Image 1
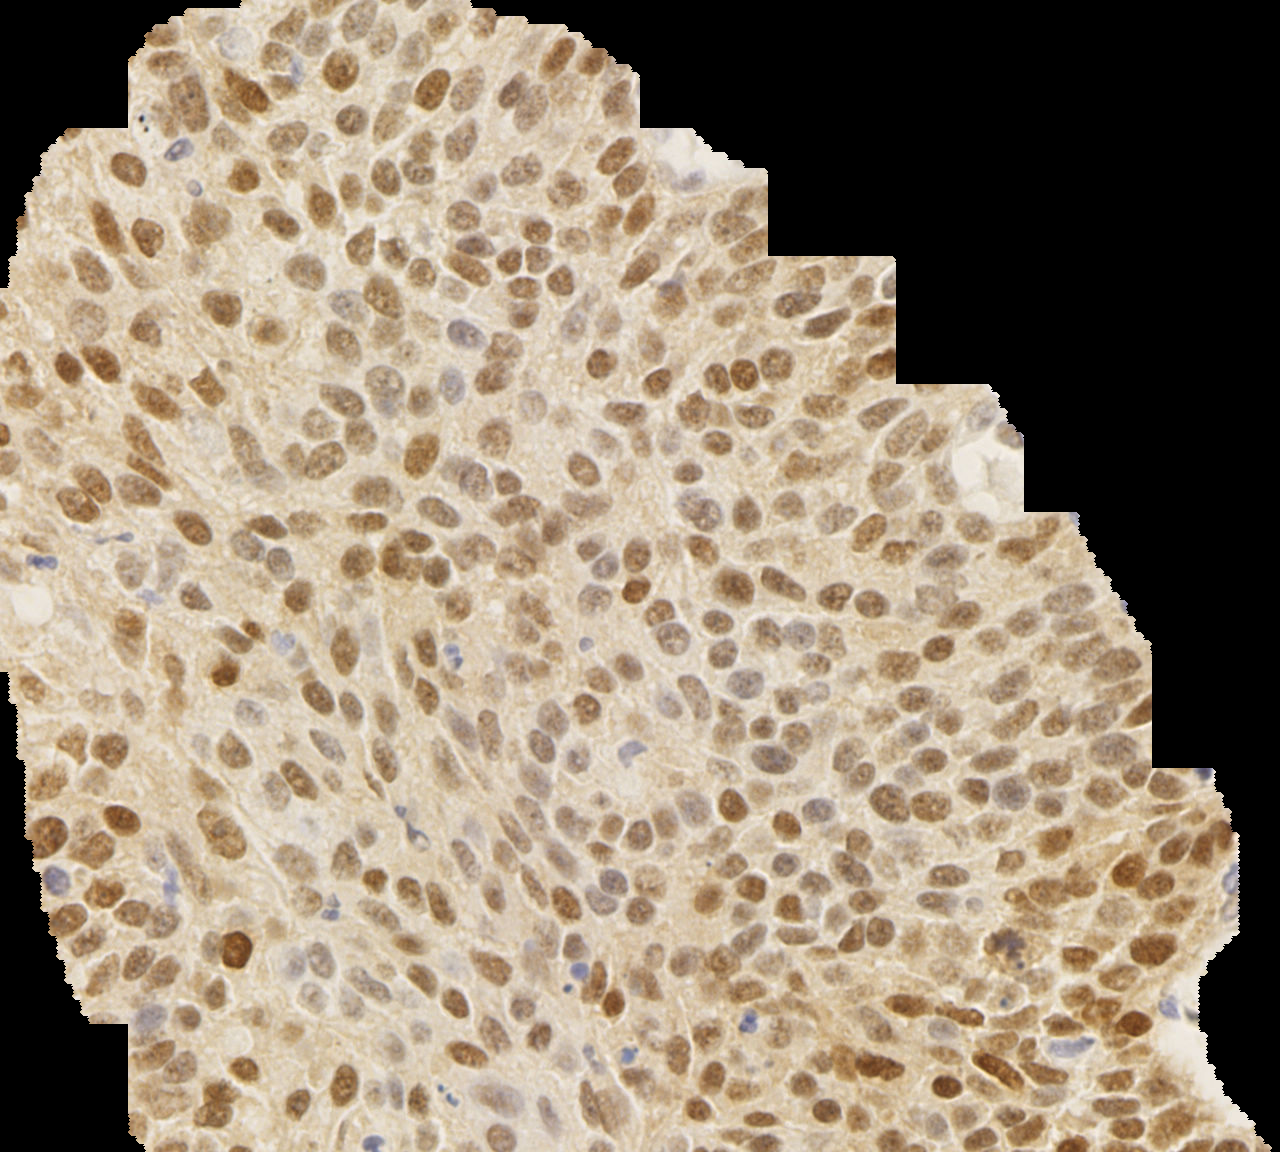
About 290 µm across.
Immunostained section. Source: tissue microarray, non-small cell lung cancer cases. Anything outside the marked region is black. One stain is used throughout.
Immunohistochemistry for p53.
Tissue type: tumor cells.
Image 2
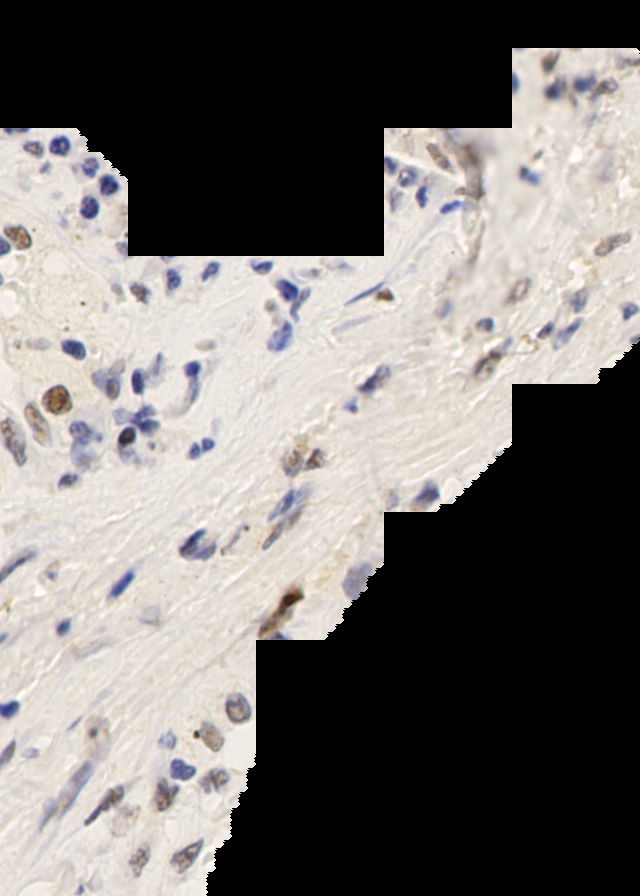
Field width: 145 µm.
The field consists mainly of stroma.
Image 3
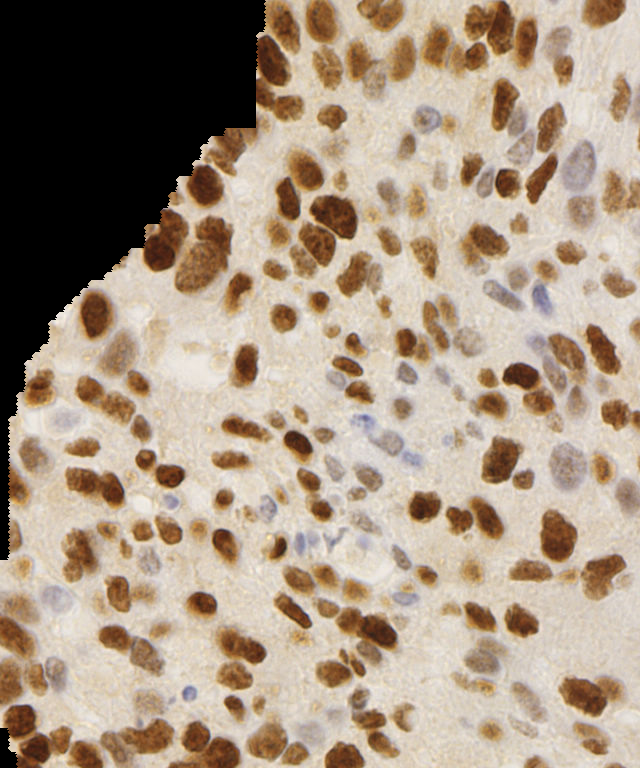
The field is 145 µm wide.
The field consists mainly of tumor cells.